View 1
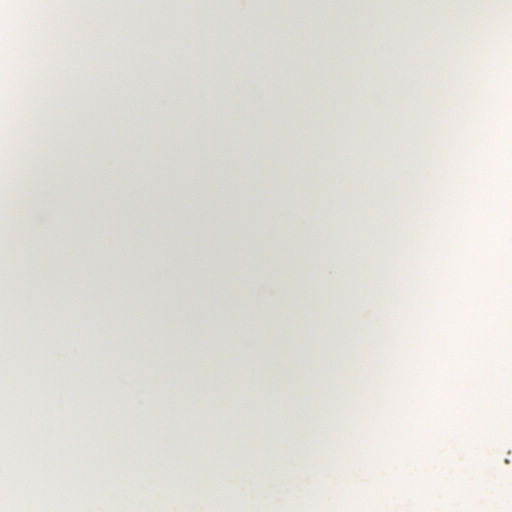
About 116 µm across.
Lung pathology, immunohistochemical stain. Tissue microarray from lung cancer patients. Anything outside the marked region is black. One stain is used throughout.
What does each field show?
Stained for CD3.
Background.
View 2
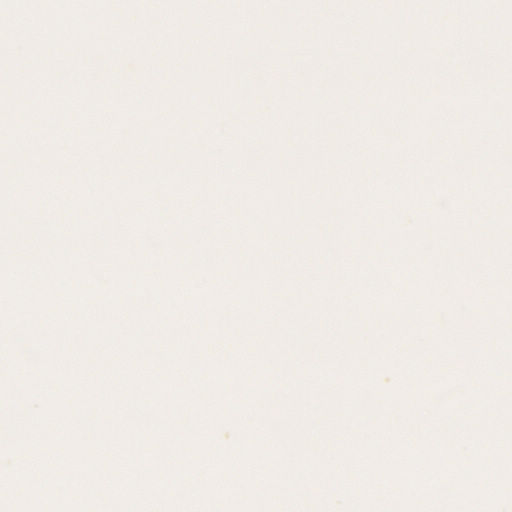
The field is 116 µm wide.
Background.
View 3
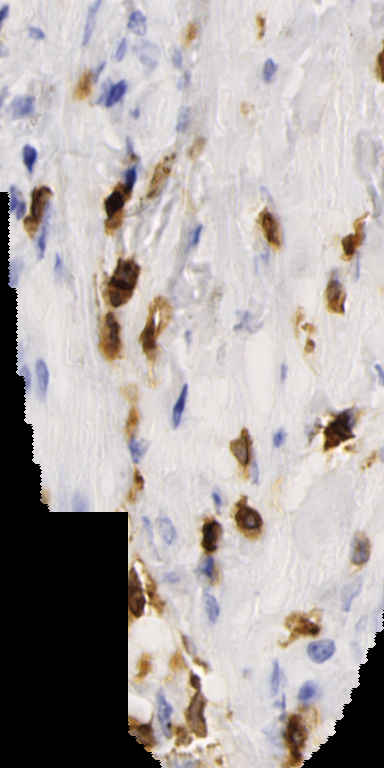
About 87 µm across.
Stroma.
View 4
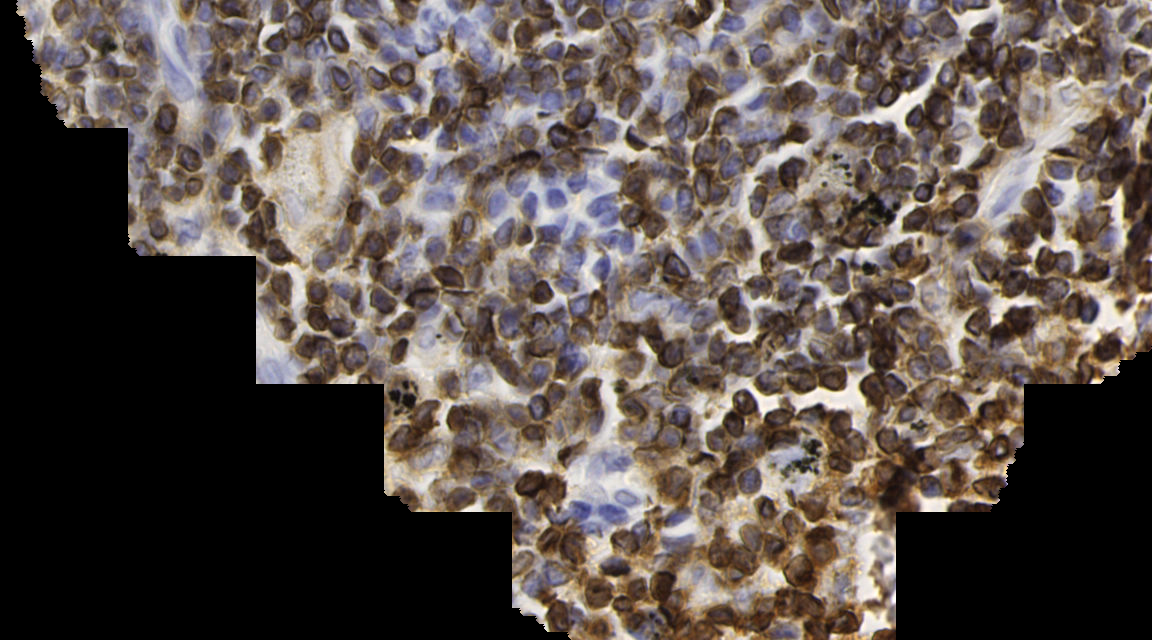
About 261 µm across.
Immune cells.
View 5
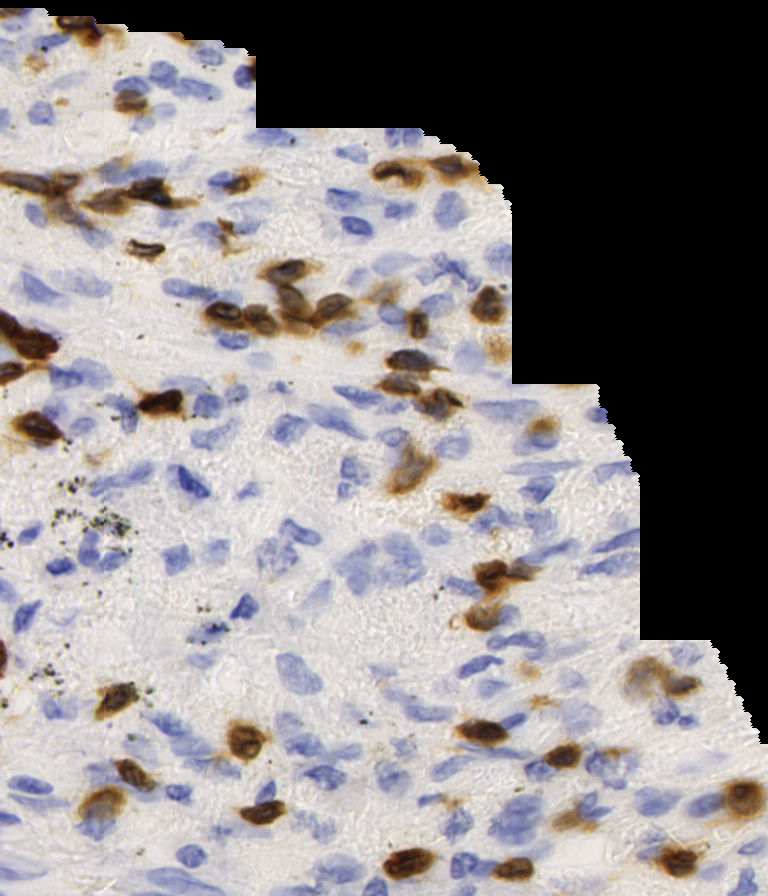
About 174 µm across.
Immune cells.
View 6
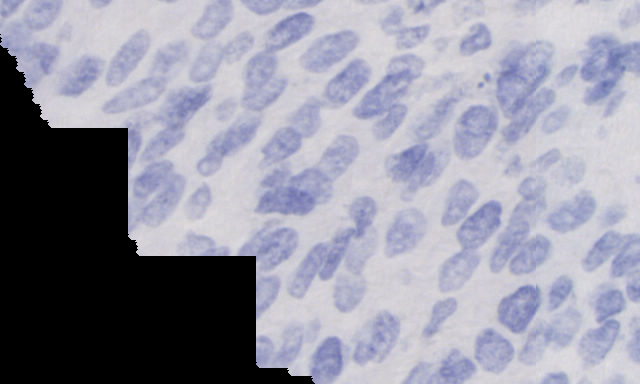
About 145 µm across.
Tumor.